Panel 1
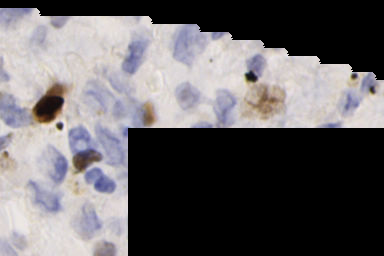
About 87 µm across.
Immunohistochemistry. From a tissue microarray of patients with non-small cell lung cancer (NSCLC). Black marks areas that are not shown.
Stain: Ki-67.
{"tissue": "alveoli"}
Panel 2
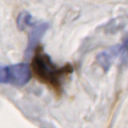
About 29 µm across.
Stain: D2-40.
{"tissue": "alveoli"}